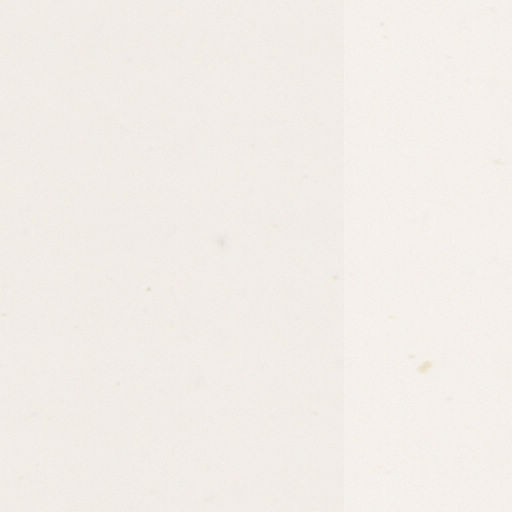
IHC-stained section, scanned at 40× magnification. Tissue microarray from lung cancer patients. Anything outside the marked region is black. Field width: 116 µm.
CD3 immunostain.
Tissue type: background.